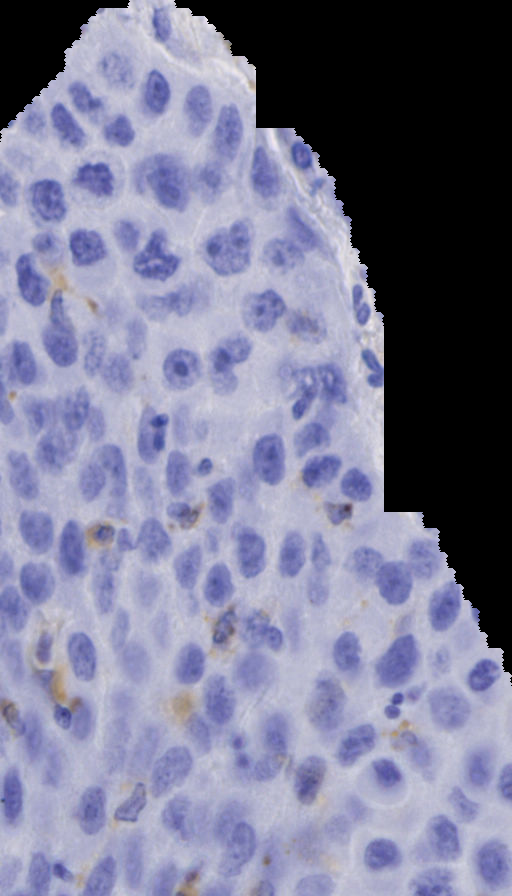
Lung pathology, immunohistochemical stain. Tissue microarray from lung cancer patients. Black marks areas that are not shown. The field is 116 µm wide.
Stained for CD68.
Tumor cells.